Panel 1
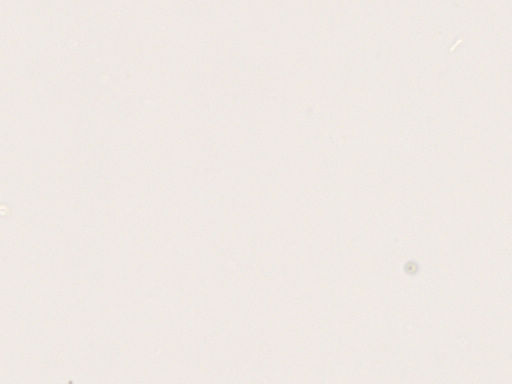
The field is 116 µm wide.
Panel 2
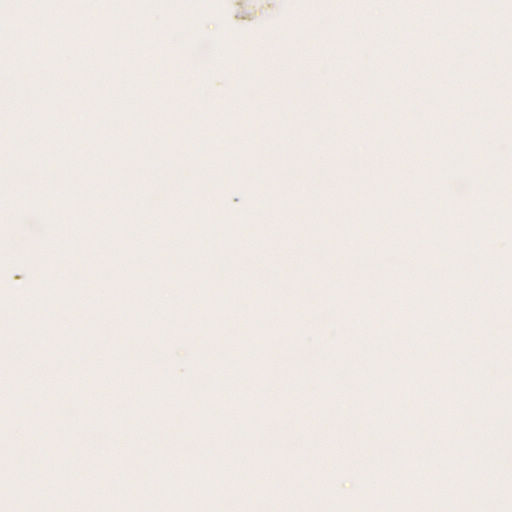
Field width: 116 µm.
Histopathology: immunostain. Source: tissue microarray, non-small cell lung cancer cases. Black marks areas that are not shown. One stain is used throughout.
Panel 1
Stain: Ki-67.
{"tissue": "background"}
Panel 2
{"tissue": "background"}